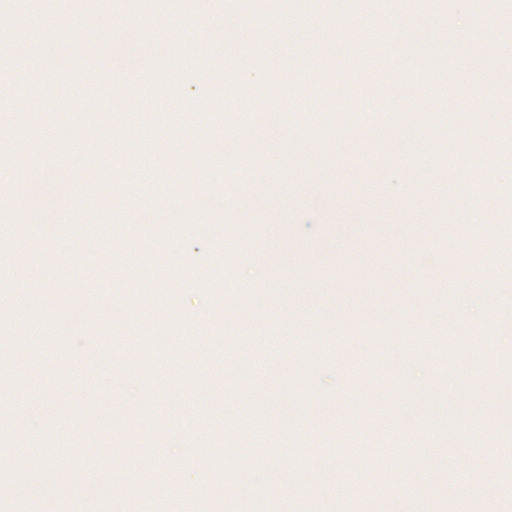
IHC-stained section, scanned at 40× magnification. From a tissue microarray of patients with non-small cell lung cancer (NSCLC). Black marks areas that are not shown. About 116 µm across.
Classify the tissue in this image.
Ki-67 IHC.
Background.